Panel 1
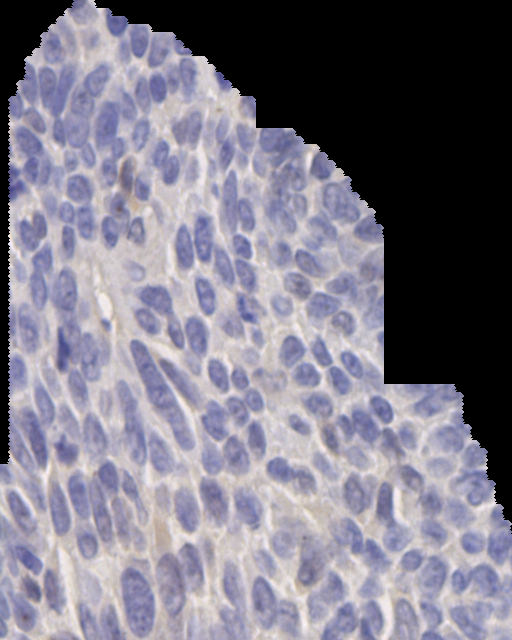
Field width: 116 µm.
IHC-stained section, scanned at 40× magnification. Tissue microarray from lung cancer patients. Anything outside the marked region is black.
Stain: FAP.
Predominantly tumor tissue.
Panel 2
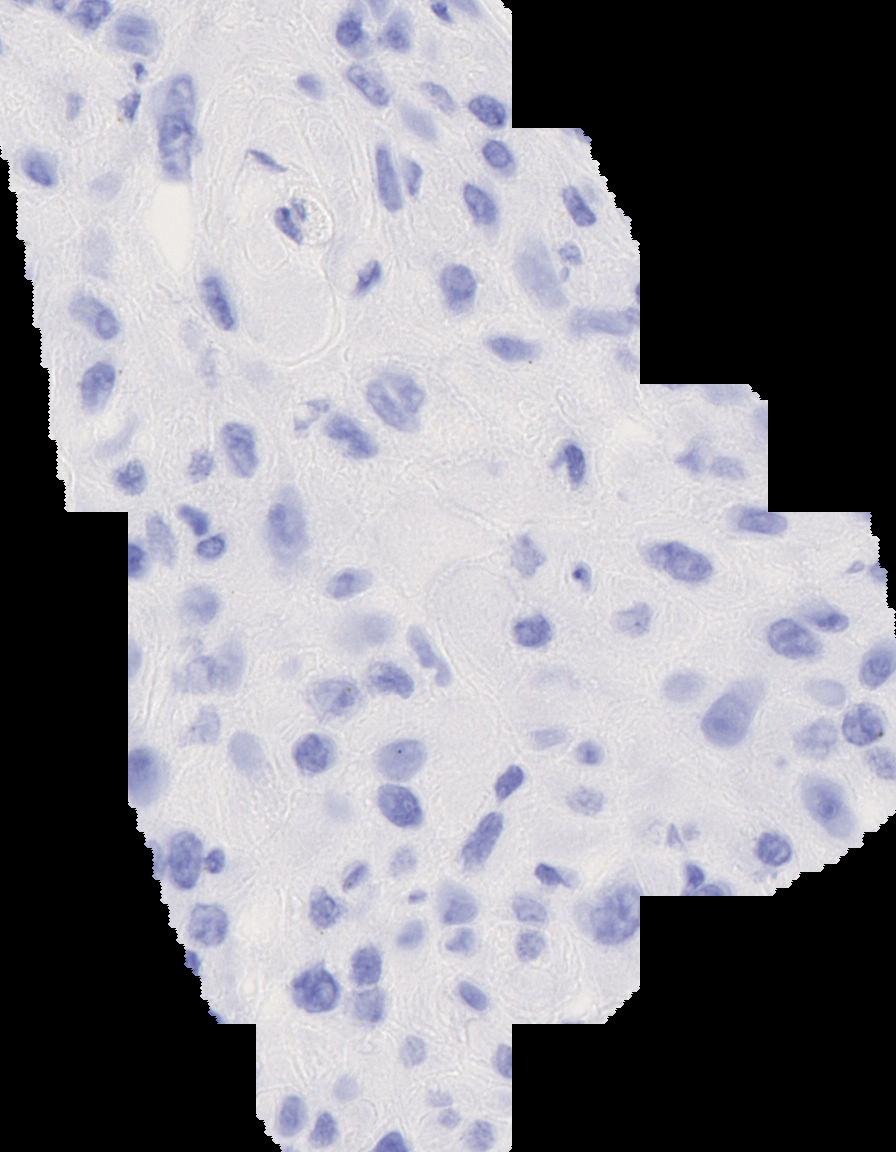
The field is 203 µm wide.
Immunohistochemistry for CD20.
The region was marked as tumor tissue.
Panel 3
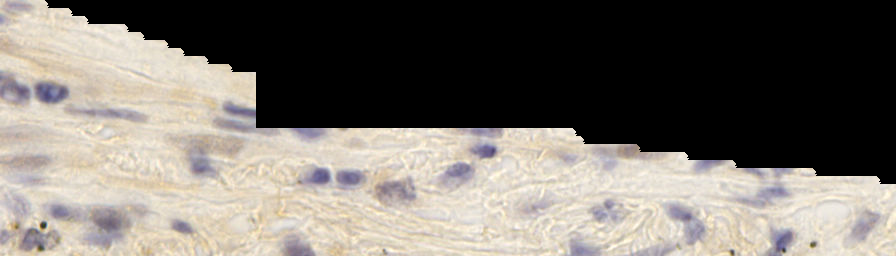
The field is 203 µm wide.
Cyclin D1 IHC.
Predominantly stromal tissue.